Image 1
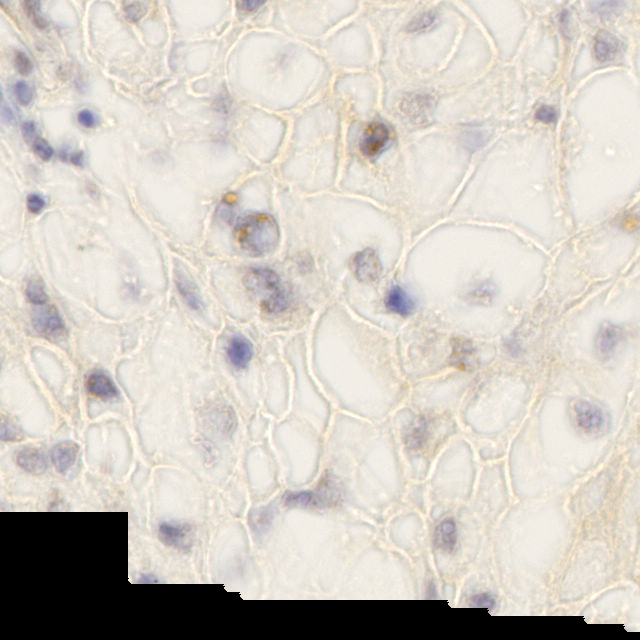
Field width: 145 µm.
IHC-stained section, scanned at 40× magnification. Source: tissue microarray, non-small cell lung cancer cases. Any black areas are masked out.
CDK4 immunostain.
Tumor tissue.
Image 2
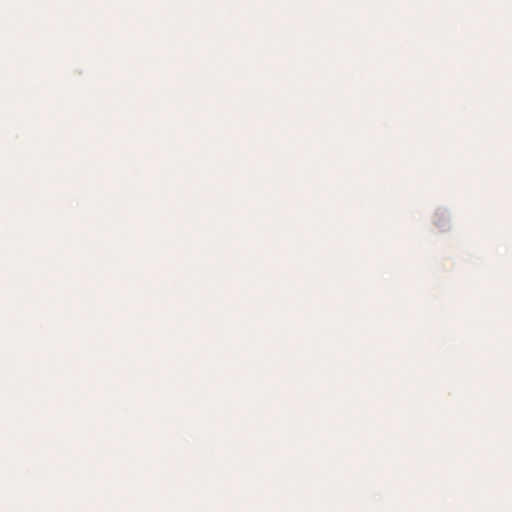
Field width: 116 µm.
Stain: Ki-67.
Tissue type: background.
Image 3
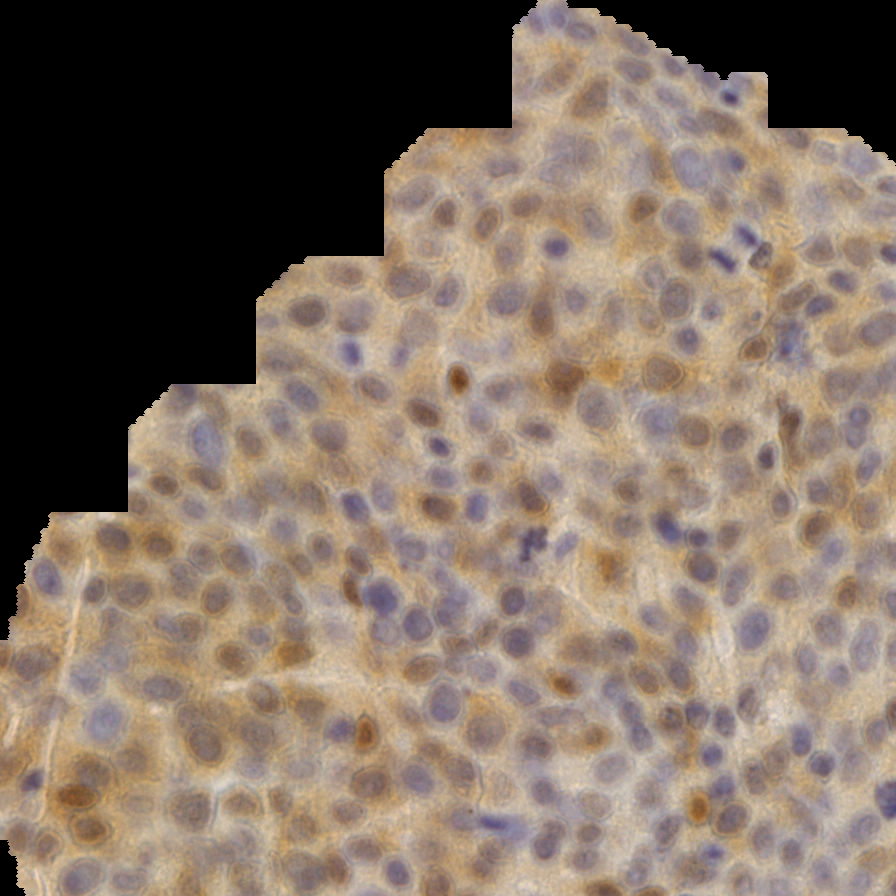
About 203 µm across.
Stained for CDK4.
The field consists mainly of tumor tissue.